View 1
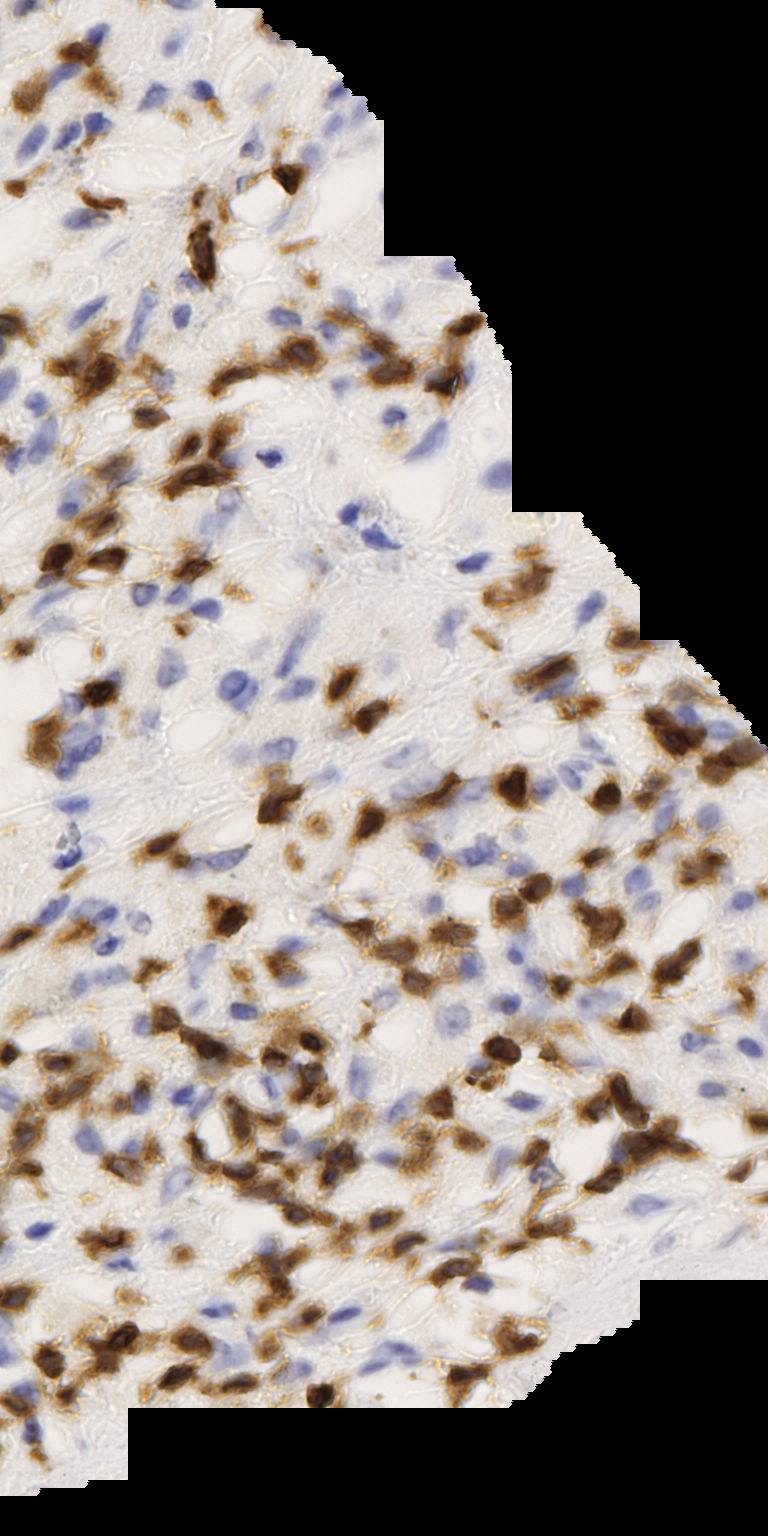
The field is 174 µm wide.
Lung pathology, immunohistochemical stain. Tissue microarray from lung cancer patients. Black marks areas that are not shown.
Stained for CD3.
{"tissue": "immune cells"}
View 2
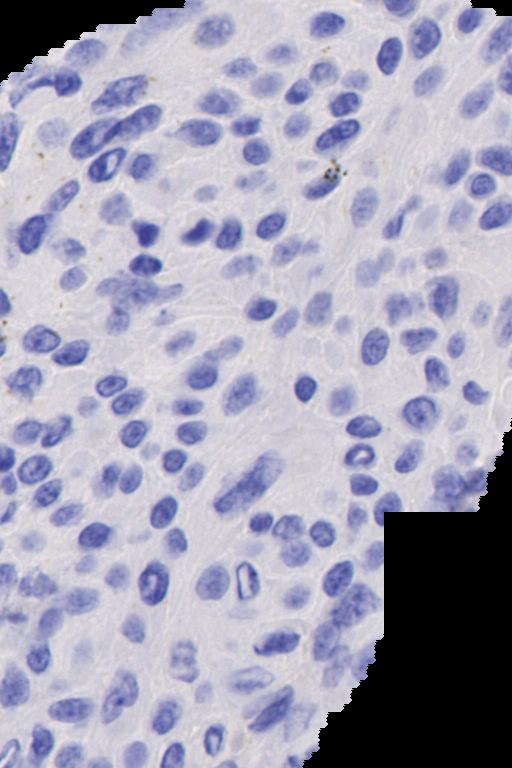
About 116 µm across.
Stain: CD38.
{"tissue": "tumor"}
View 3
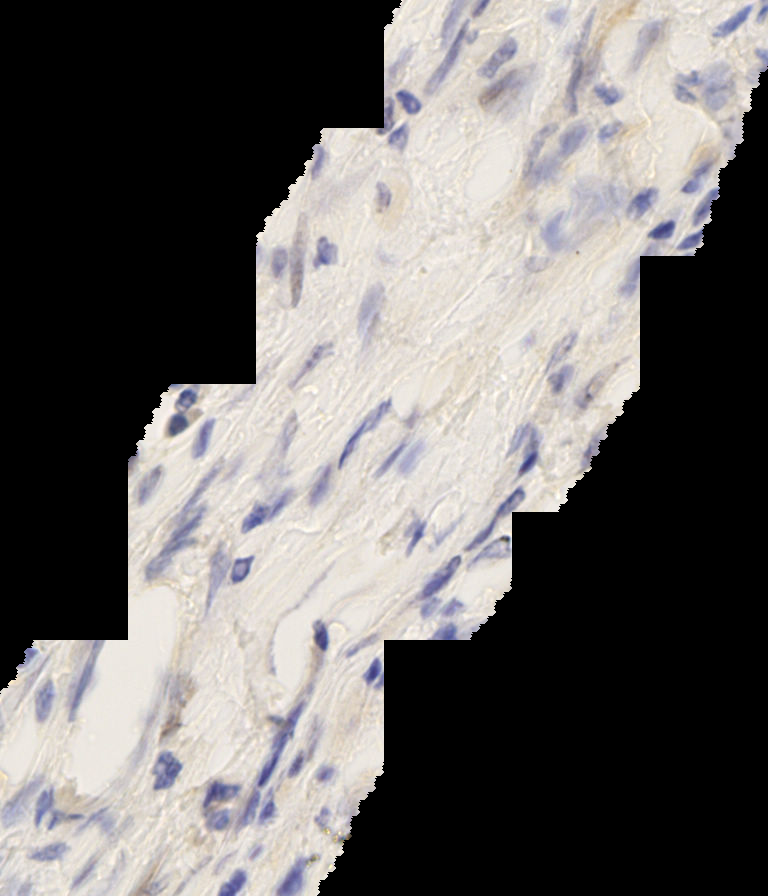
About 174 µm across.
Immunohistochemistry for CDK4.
{"tissue": "stroma"}